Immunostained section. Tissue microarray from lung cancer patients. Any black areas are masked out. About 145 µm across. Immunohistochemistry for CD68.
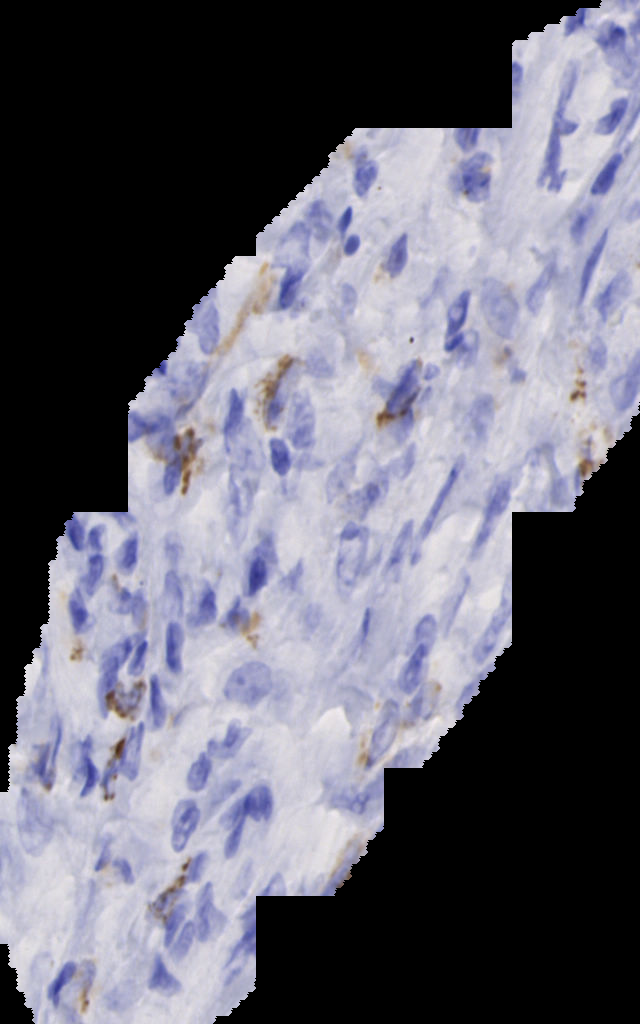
This field shows stroma.